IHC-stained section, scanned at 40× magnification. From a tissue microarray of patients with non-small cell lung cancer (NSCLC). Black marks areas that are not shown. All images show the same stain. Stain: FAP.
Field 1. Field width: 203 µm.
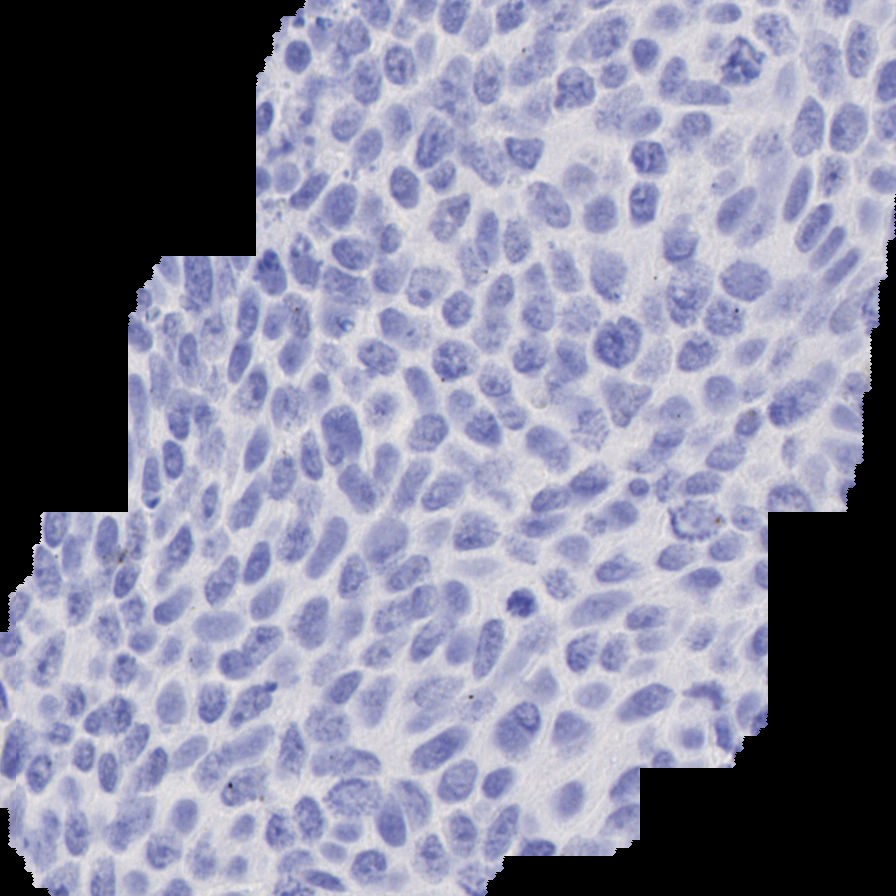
Tissue type: tumor tissue.
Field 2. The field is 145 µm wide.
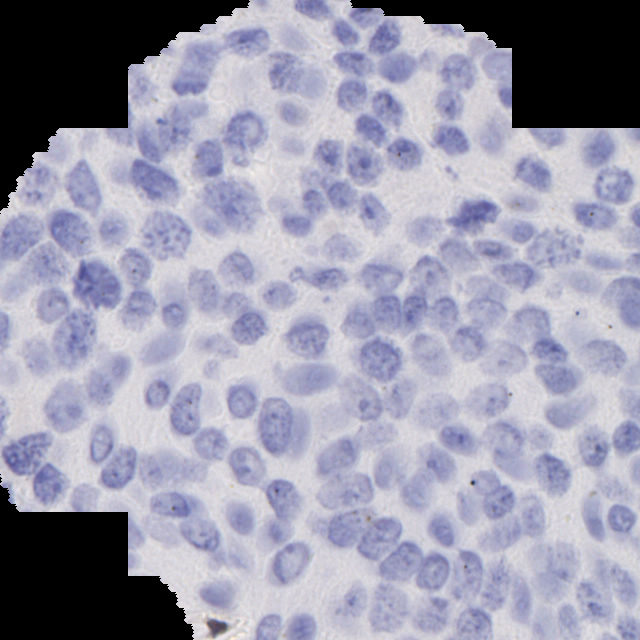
The field consists mainly of tumor tissue.
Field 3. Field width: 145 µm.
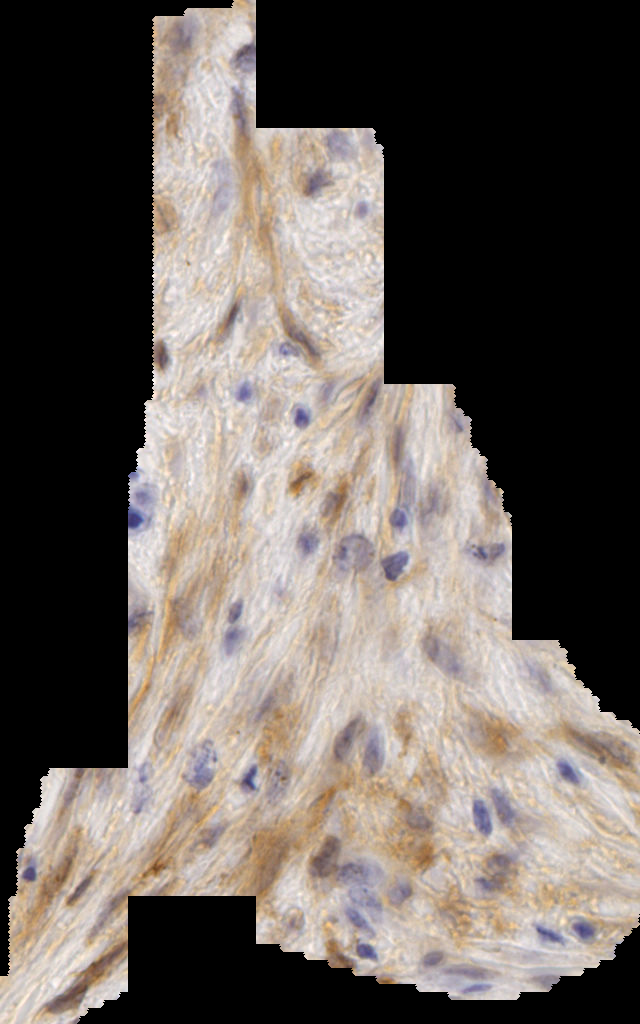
Stroma.